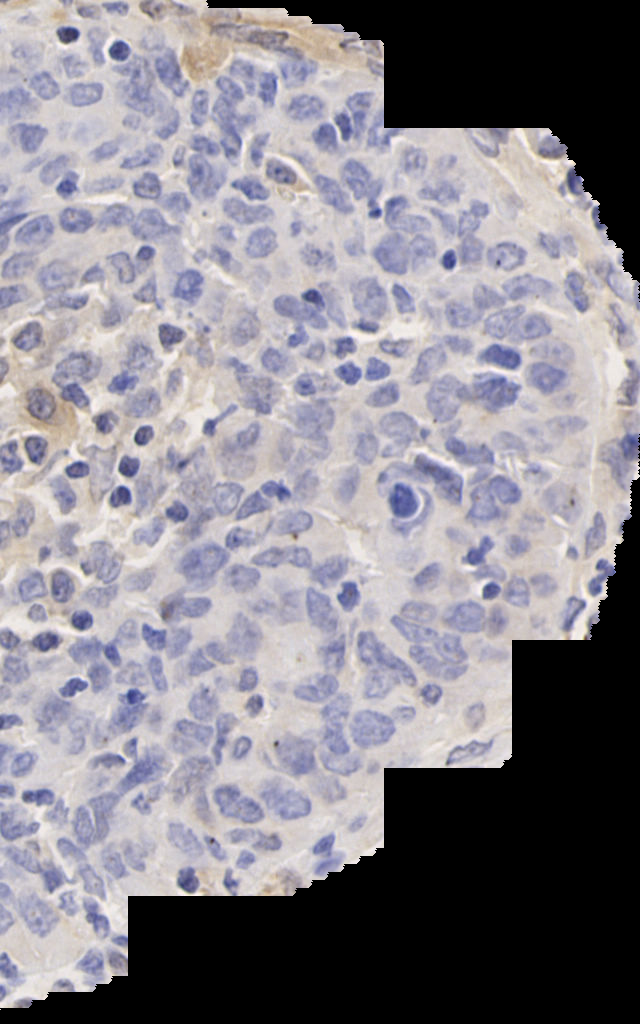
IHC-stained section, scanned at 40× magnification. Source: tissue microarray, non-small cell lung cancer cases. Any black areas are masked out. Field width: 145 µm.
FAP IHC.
The field consists mainly of tumor cells.